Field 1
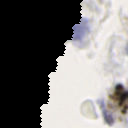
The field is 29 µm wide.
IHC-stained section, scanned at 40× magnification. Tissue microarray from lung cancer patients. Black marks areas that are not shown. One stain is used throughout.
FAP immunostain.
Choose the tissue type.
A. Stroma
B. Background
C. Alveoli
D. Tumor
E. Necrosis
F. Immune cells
C. Alveoli
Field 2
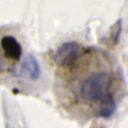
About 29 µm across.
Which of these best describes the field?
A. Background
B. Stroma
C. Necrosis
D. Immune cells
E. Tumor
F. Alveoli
F. Alveoli